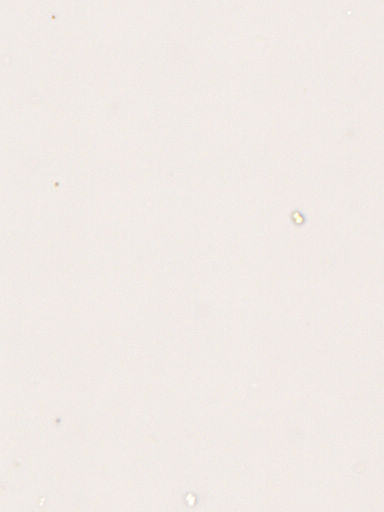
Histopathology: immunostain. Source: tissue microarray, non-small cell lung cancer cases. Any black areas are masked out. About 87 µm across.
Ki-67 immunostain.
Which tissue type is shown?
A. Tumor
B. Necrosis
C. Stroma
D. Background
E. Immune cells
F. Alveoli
D. Background